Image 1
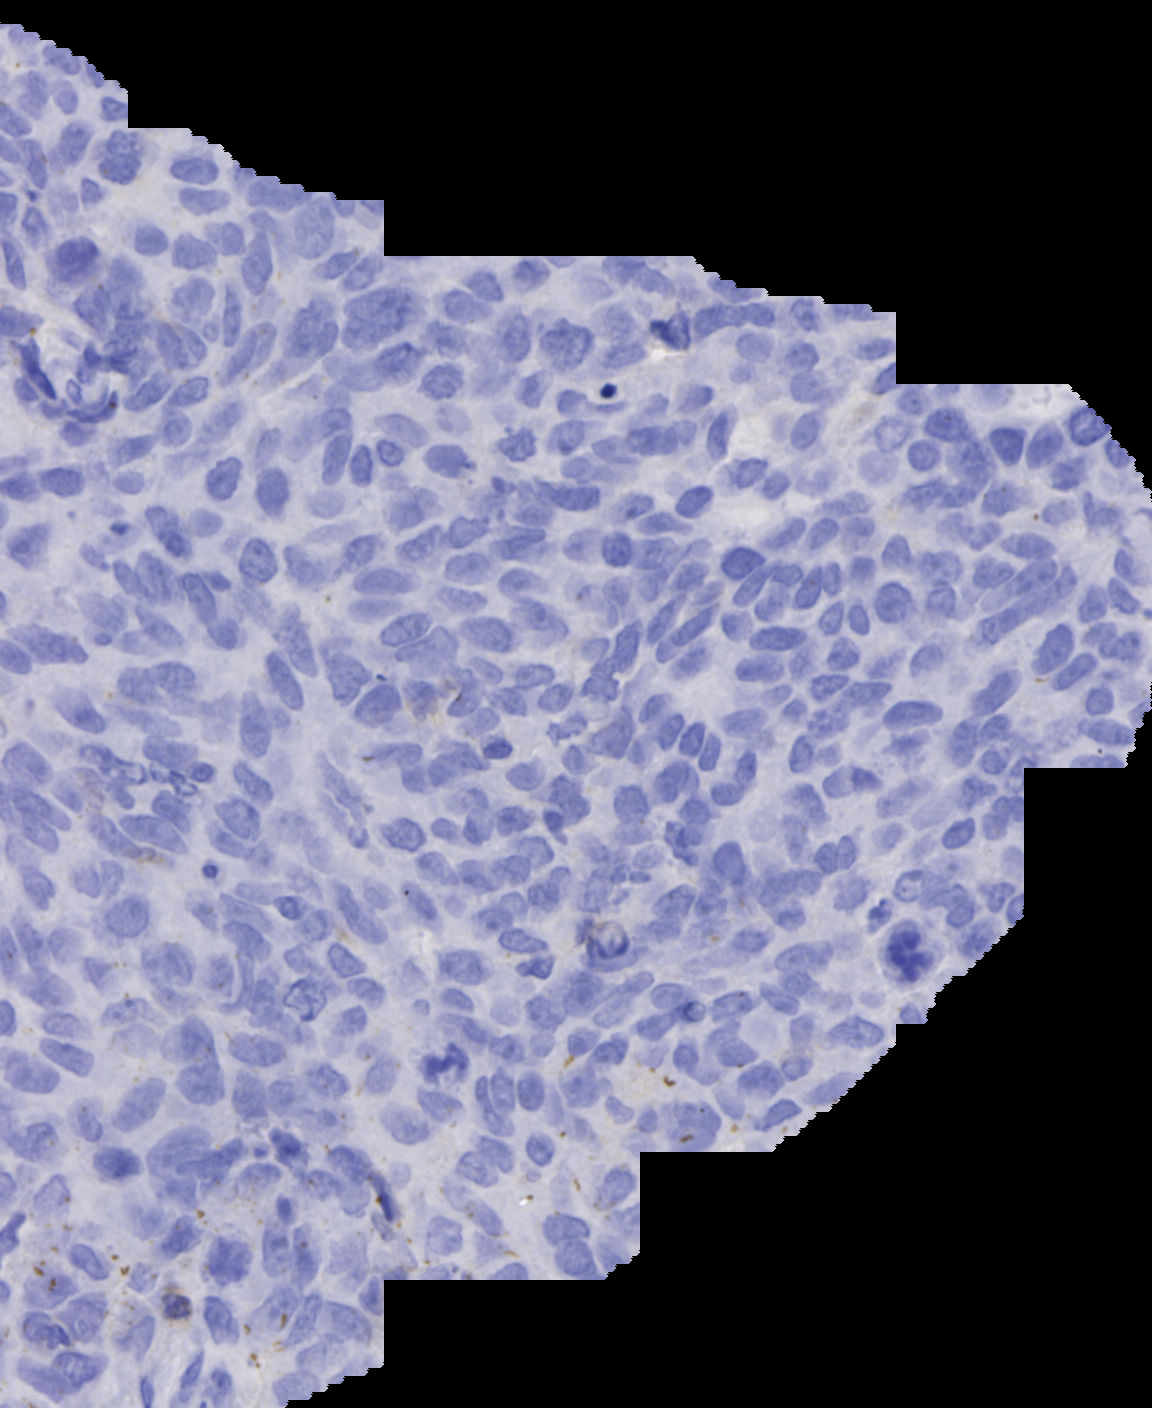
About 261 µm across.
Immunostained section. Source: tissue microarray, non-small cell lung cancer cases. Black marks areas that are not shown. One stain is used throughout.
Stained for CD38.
The field consists mainly of tumor tissue.
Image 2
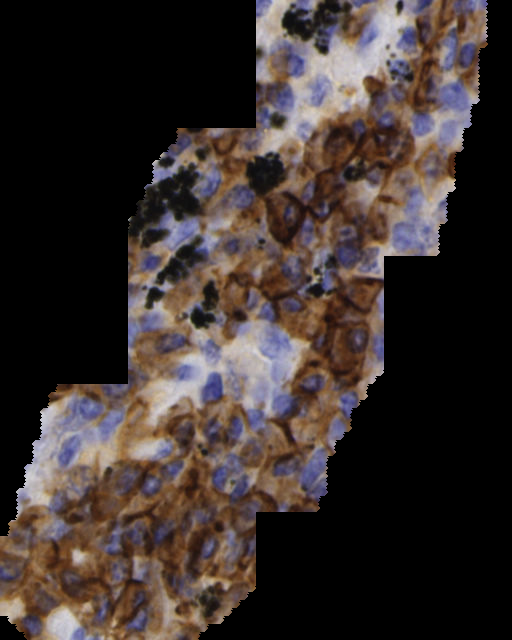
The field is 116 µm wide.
The field consists mainly of immune cells.
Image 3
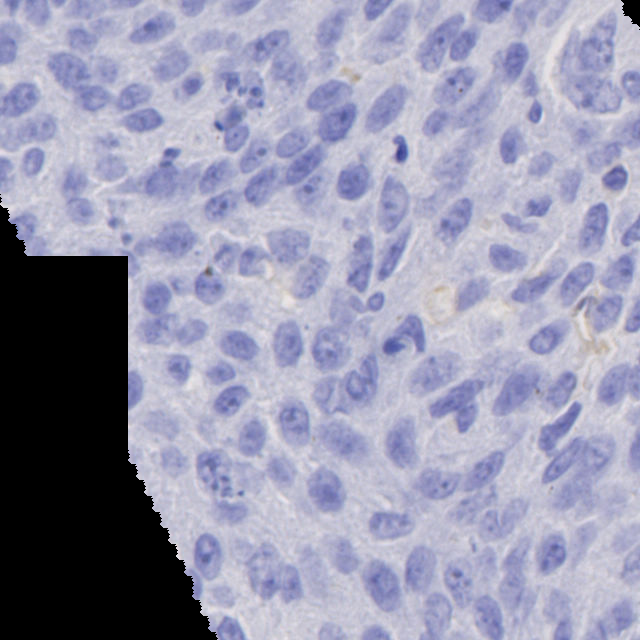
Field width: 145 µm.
This field shows tumor tissue.